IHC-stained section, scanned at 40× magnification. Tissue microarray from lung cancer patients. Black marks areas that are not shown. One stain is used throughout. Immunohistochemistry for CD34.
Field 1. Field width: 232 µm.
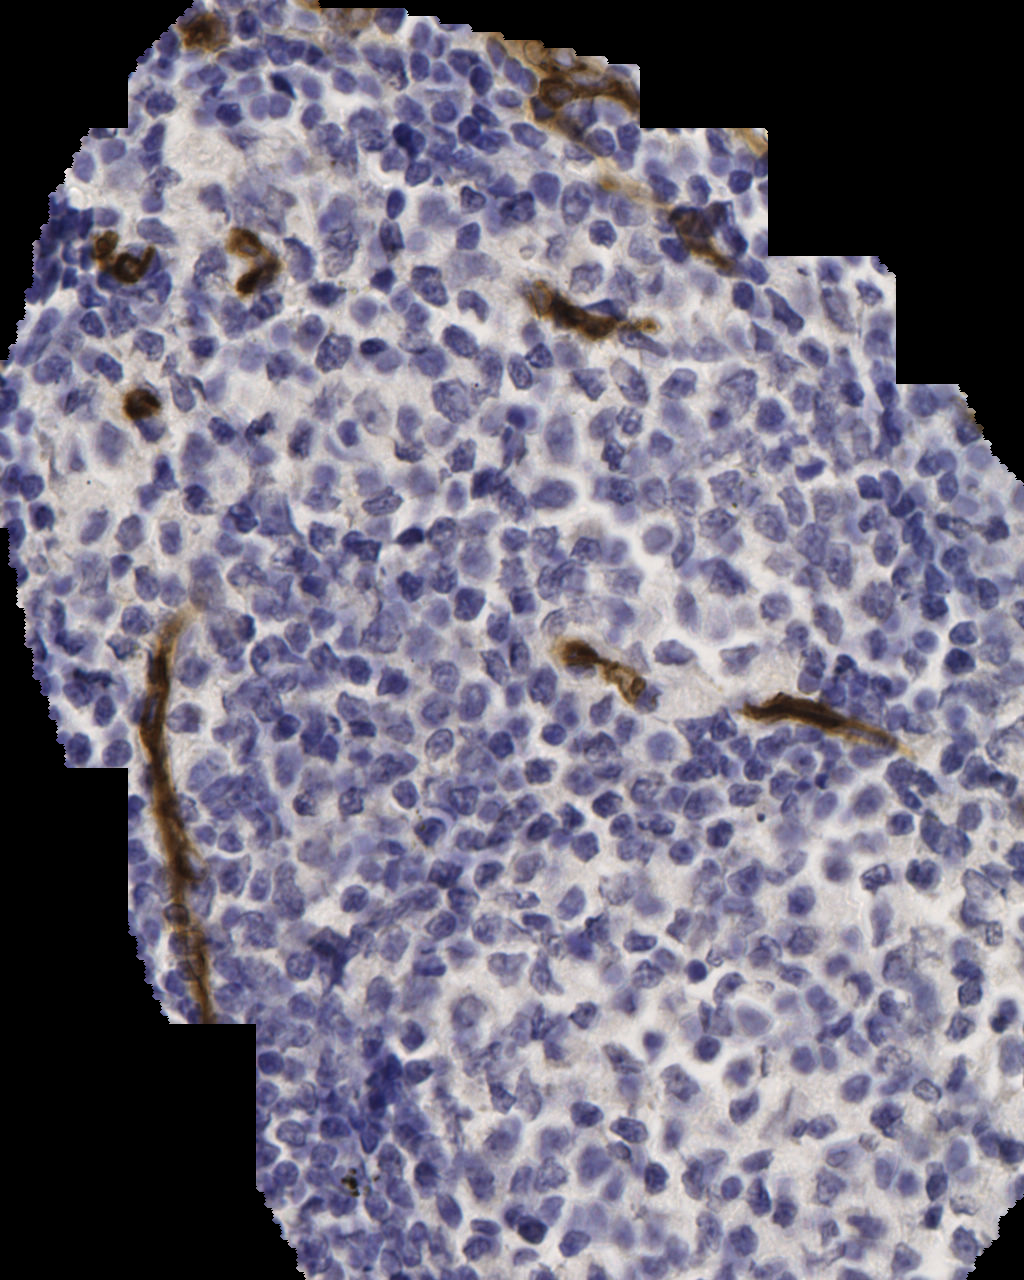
Tissue: immune cells
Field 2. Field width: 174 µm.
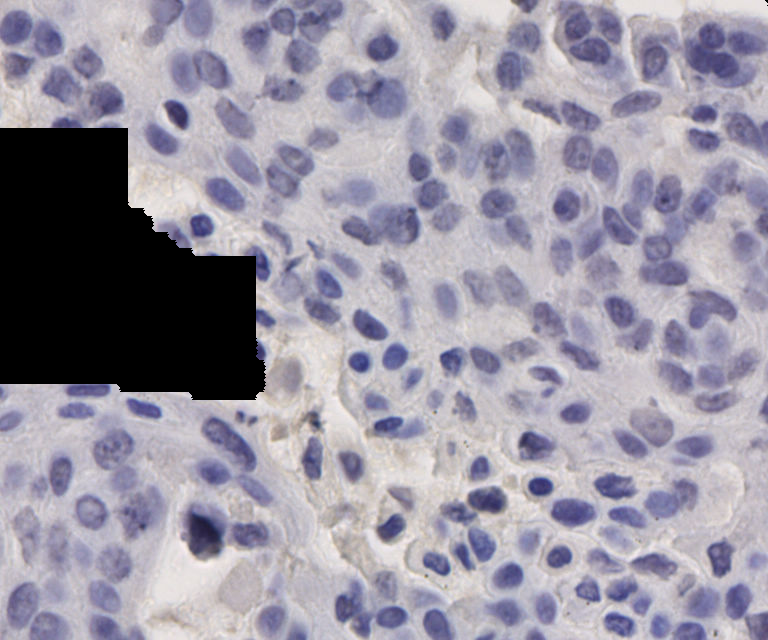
Tissue: tumor